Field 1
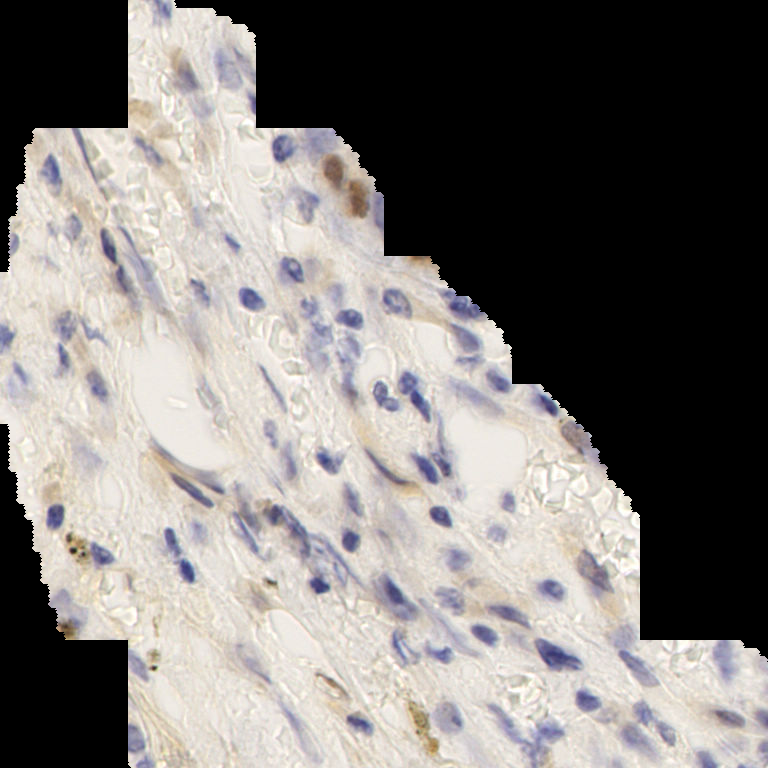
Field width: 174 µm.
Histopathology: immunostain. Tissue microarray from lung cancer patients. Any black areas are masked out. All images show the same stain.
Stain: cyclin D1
Tissue: stroma
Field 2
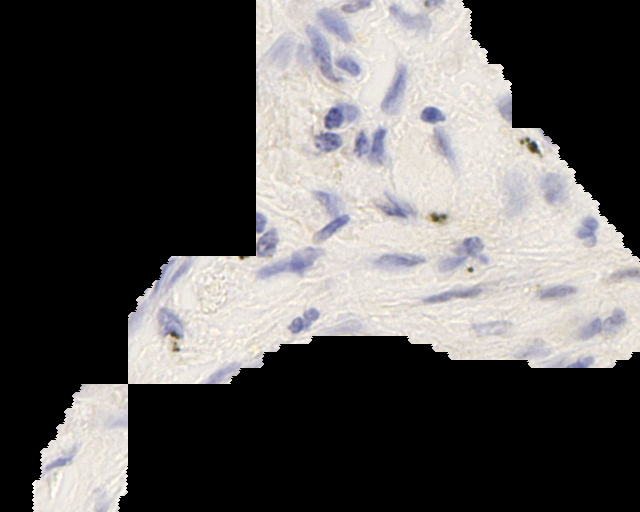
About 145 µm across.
Tissue: stroma